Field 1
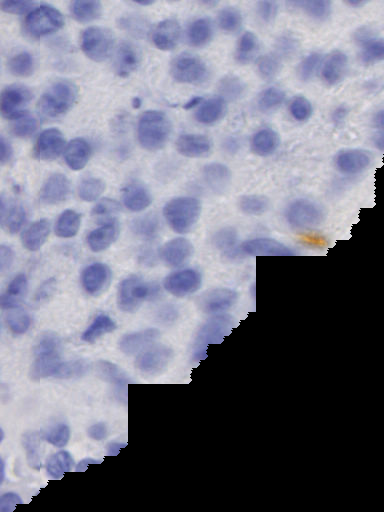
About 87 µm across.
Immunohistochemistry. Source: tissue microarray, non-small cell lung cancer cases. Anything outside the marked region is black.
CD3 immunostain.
This field shows tumor tissue.
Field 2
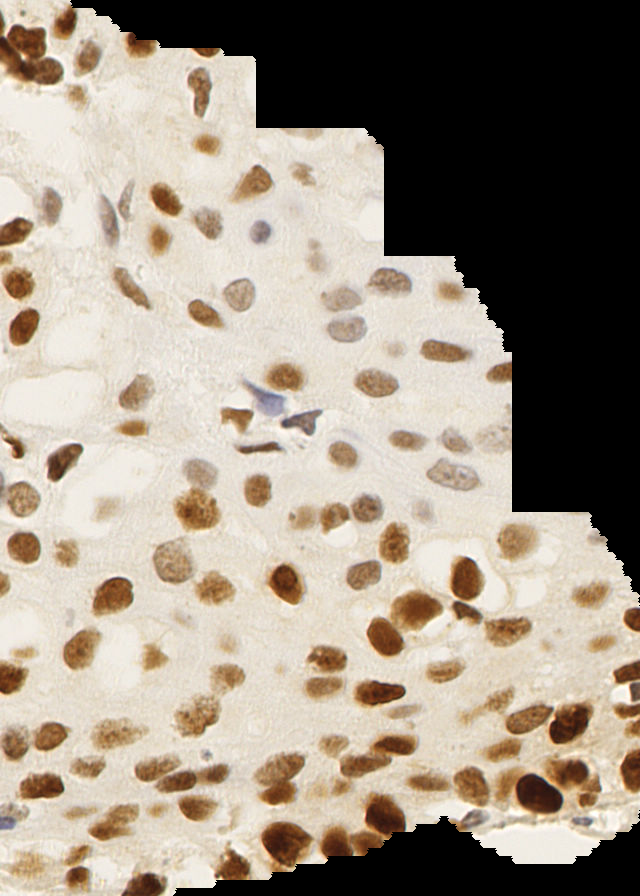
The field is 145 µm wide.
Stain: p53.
Predominantly tumor tissue.
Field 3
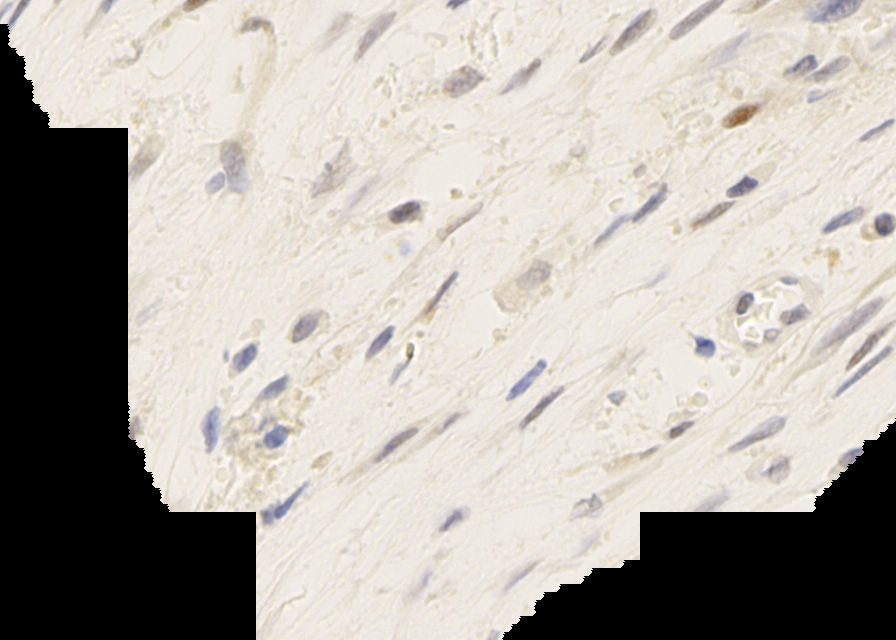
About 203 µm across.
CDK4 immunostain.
The field consists mainly of stroma.